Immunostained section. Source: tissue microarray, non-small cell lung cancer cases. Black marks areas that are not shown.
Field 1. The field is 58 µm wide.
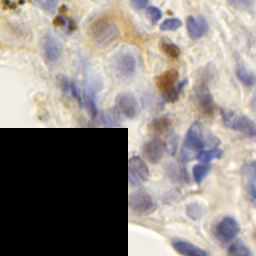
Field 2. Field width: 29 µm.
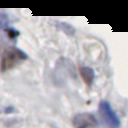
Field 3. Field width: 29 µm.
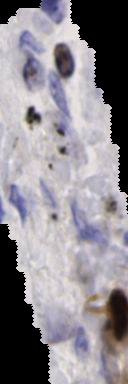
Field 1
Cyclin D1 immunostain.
Alveolar tissue.
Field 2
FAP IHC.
Tissue type: alveolar tissue.
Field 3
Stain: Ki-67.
This field shows stromal tissue.